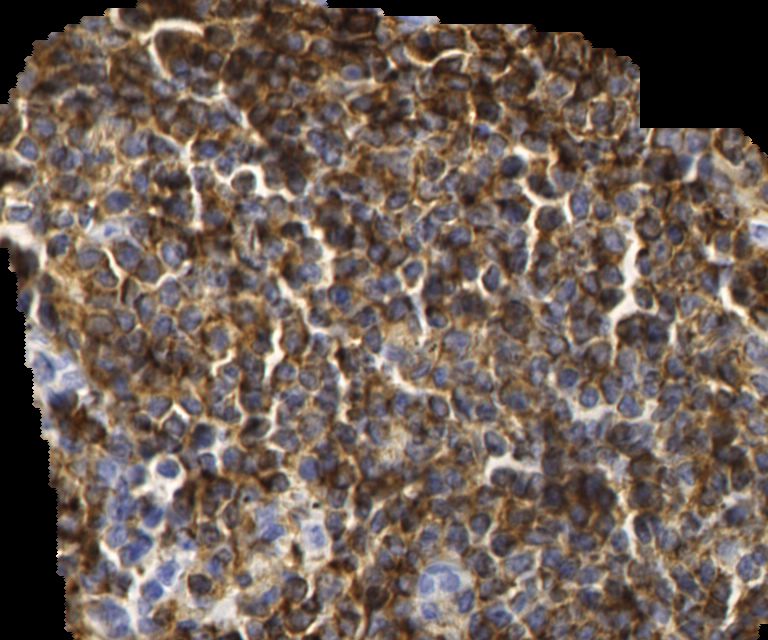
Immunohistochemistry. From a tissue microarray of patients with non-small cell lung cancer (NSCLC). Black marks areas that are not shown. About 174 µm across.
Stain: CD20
Tissue: immune cells